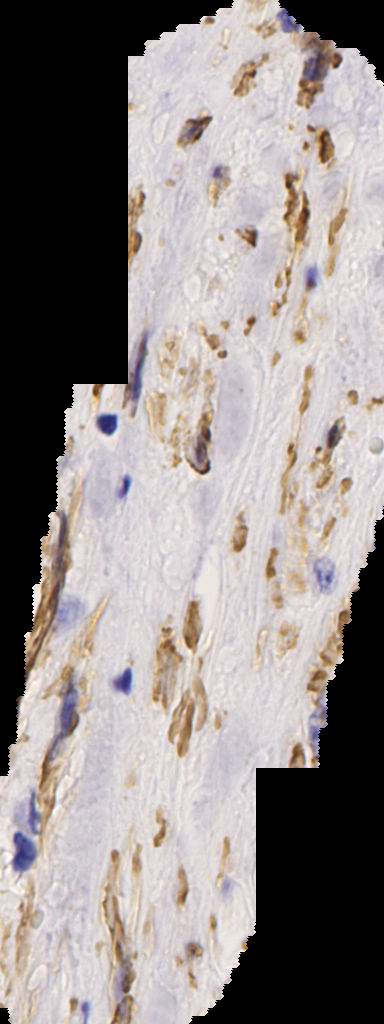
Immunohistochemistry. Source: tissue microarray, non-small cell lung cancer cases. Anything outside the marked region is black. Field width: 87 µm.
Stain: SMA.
The region was marked as stroma.